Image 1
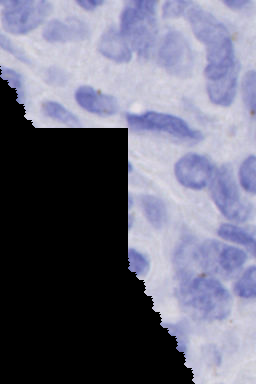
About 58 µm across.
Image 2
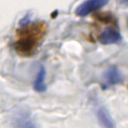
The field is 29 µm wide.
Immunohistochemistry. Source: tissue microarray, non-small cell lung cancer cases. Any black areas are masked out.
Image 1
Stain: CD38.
{"tissue": "tumor"}
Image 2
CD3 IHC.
{"tissue": "alveoli"}